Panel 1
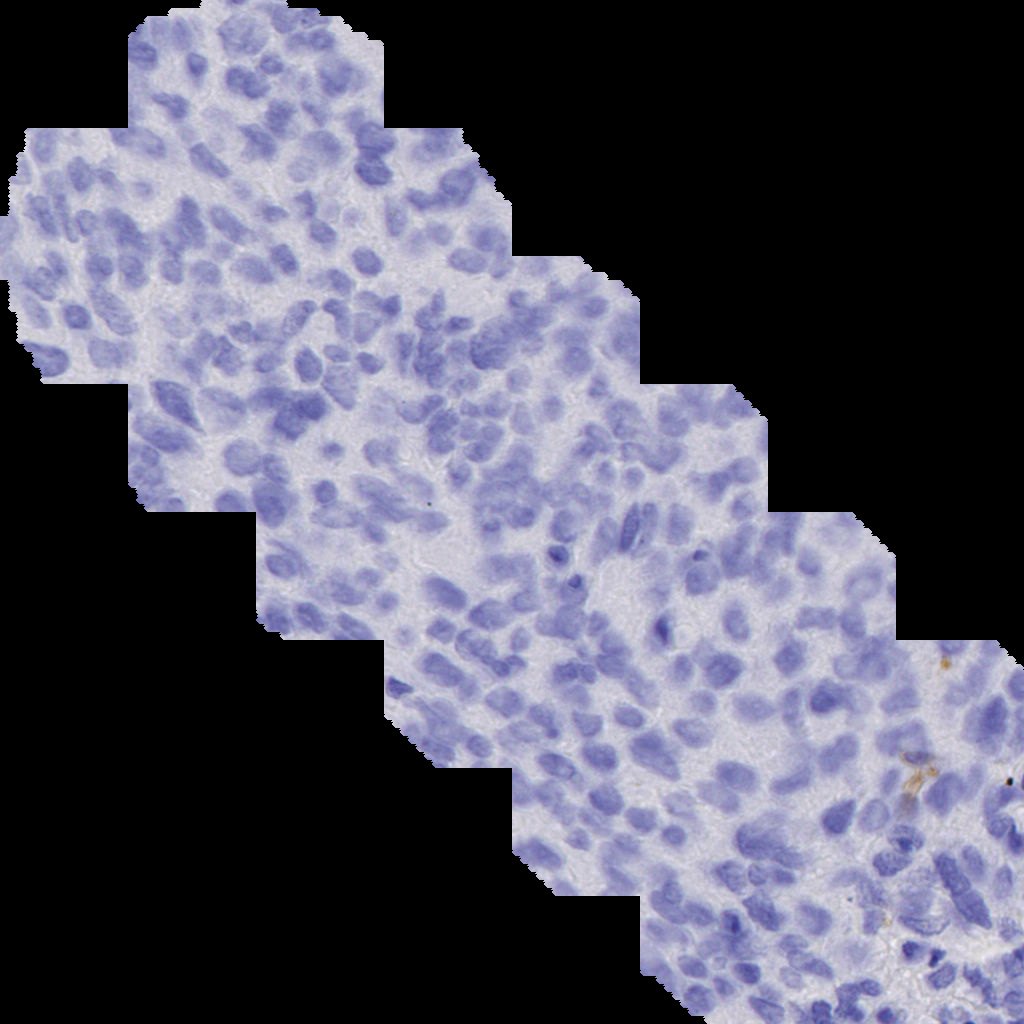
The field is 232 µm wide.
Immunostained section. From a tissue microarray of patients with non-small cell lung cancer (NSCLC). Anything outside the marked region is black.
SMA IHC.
Predominantly tumor.
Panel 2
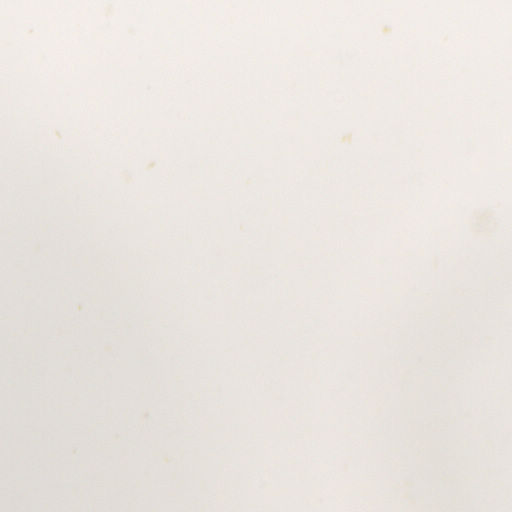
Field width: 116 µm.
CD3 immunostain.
Background.
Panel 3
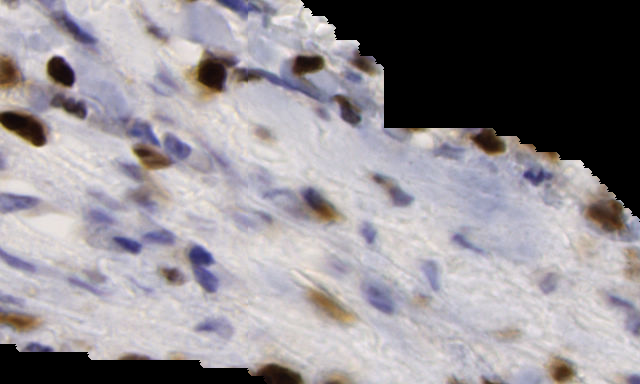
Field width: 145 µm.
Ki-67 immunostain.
This field shows stromal tissue.